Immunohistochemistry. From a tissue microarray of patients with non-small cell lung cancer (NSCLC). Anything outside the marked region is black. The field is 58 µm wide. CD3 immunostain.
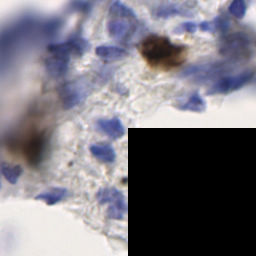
Alveoli.